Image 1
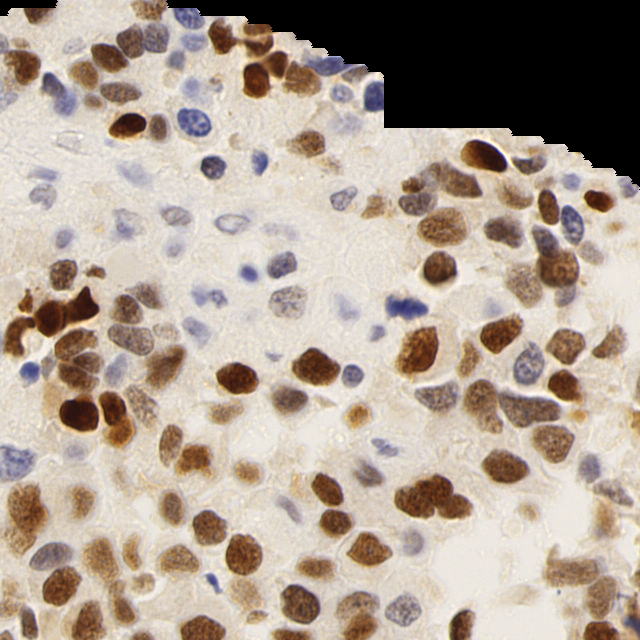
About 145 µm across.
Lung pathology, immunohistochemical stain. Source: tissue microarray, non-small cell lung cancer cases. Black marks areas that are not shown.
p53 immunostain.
The region was marked as tumor tissue.
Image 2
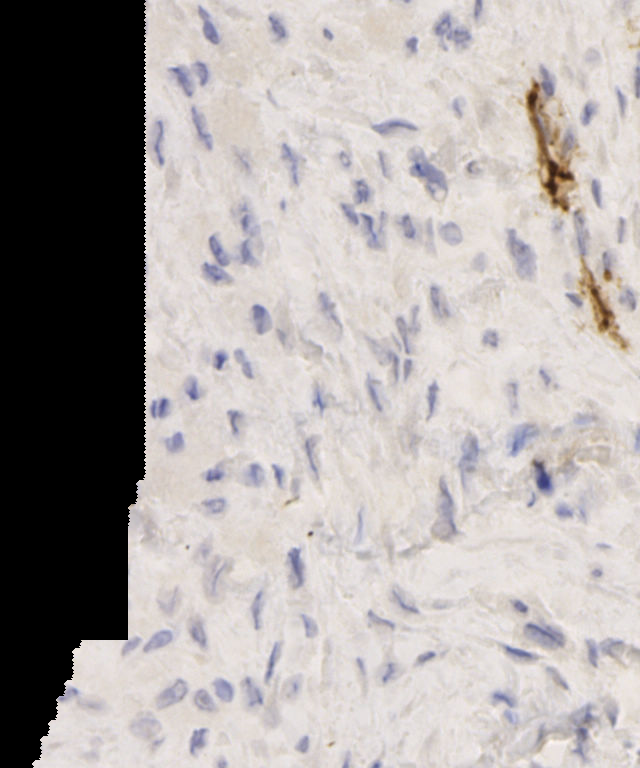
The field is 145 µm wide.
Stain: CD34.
This field shows stroma.
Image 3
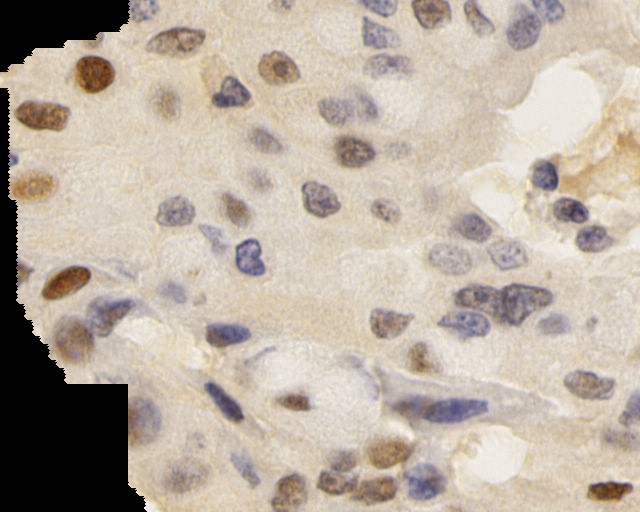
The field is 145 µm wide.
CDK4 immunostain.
Tissue type: tumor tissue.